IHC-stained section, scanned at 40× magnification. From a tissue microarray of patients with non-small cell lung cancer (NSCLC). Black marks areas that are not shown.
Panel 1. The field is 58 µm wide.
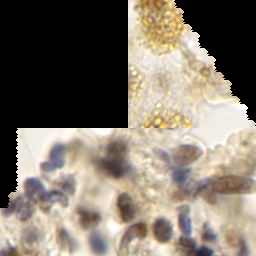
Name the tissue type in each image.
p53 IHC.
Alveolar tissue.
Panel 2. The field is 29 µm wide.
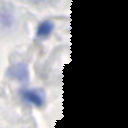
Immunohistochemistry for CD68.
Alveolar tissue.
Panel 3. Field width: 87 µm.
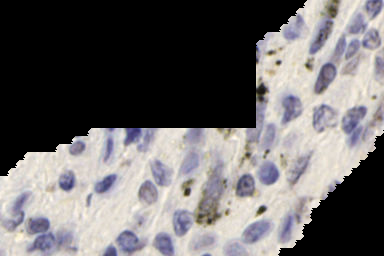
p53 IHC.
Stroma.